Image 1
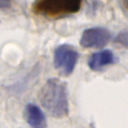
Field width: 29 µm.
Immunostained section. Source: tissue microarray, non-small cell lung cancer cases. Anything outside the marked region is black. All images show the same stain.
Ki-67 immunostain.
The field consists mainly of alveoli.
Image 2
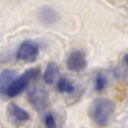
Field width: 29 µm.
The field consists mainly of alveoli.